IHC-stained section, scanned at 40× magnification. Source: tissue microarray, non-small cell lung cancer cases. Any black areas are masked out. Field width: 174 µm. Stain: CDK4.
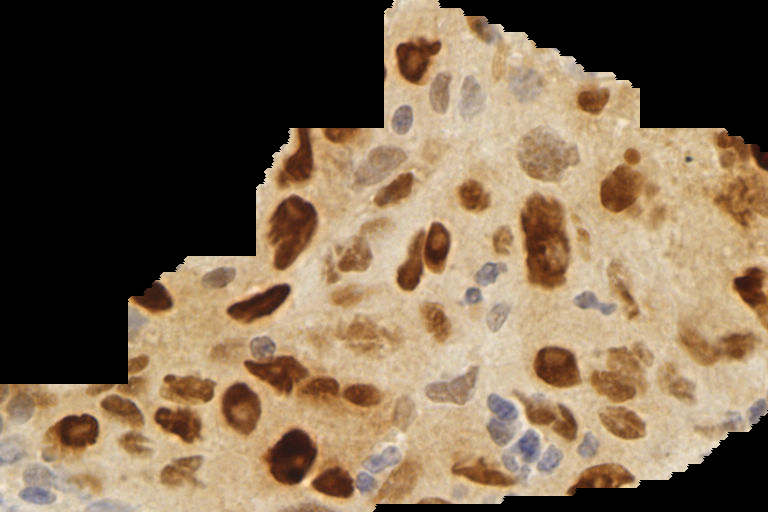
The field consists mainly of tumor tissue.